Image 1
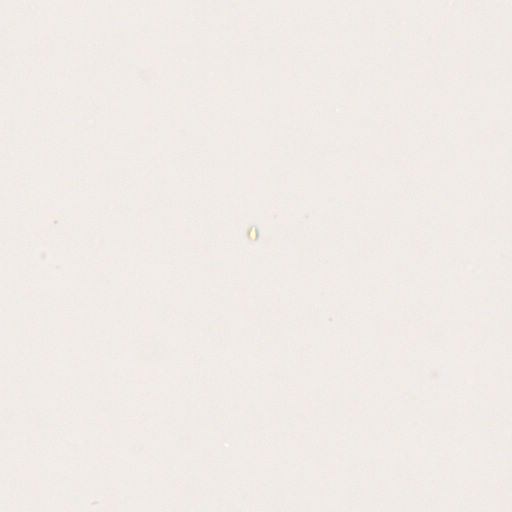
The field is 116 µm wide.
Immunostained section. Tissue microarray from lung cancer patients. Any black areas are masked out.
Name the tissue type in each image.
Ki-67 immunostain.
Background.
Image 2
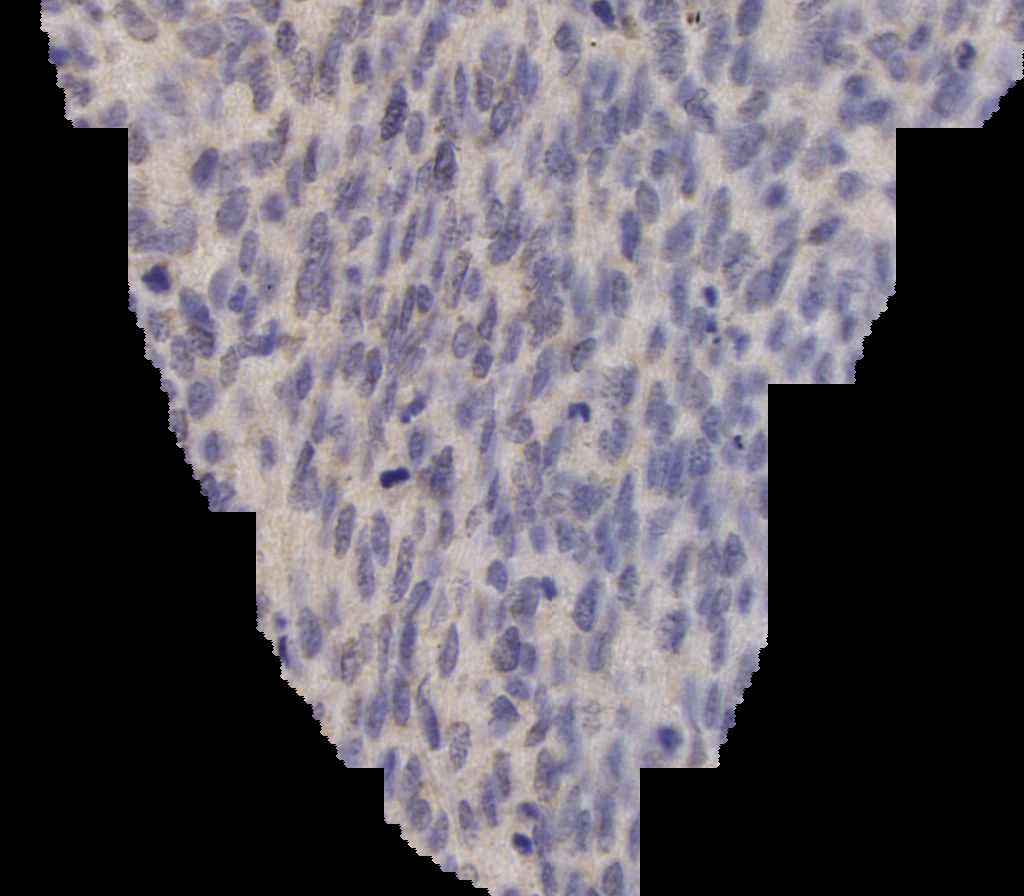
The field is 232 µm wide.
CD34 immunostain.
Tumor cells.
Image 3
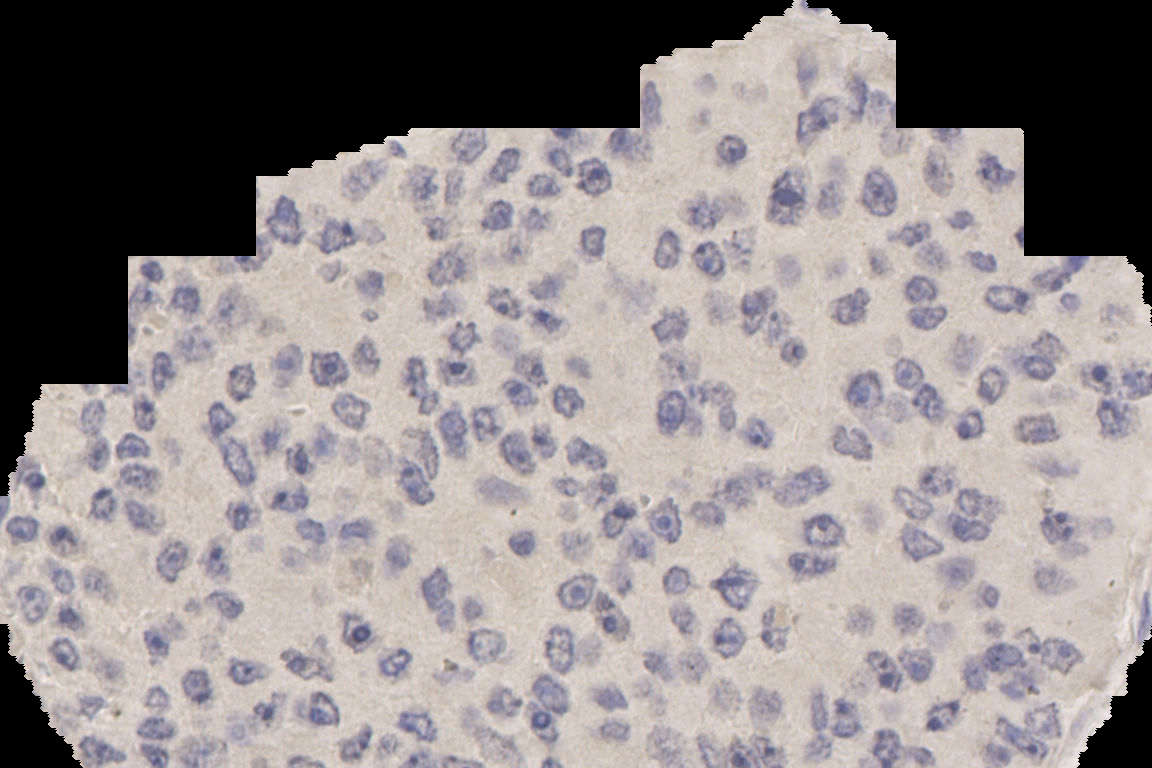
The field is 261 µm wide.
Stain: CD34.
Tumor cells.
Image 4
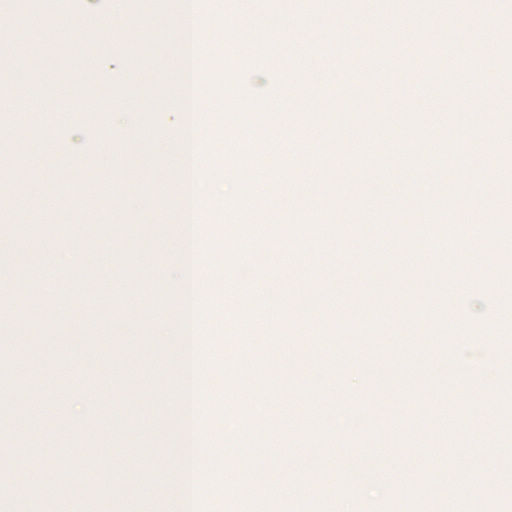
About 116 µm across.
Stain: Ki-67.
Background.